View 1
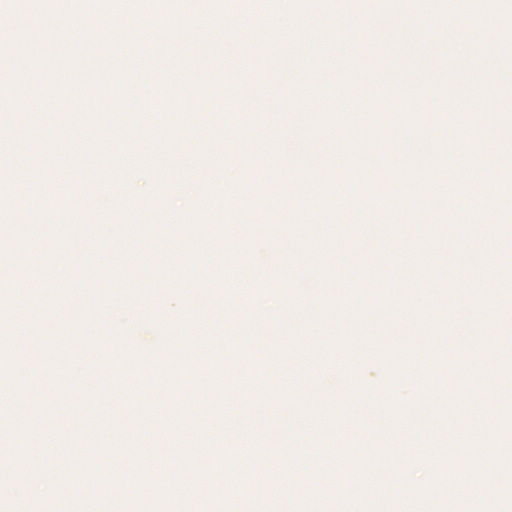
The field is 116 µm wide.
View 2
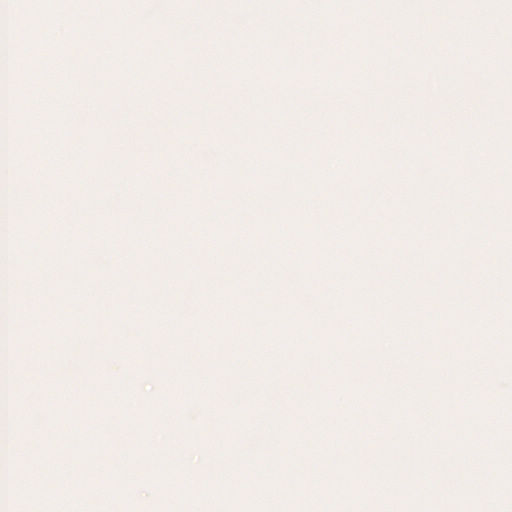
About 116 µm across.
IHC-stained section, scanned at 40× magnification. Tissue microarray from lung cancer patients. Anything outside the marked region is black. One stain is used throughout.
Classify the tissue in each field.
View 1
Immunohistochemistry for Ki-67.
Background.
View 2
Background.